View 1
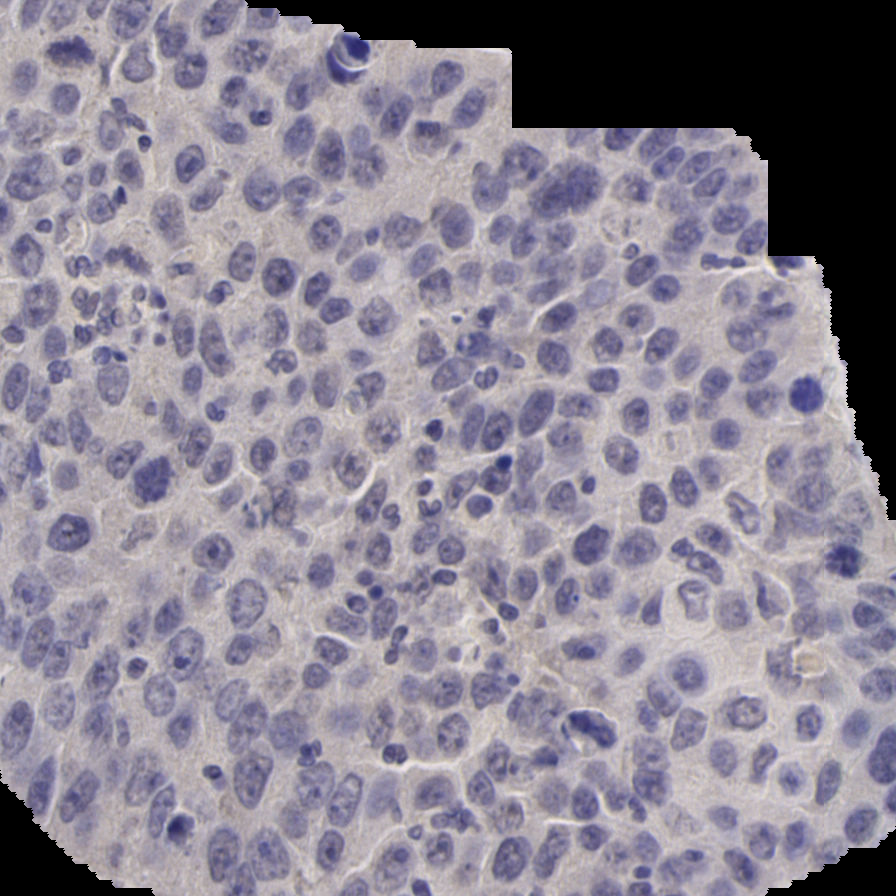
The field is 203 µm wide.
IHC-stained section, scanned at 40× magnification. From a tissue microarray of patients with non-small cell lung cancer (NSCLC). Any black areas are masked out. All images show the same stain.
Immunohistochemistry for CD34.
The field consists mainly of tumor cells.
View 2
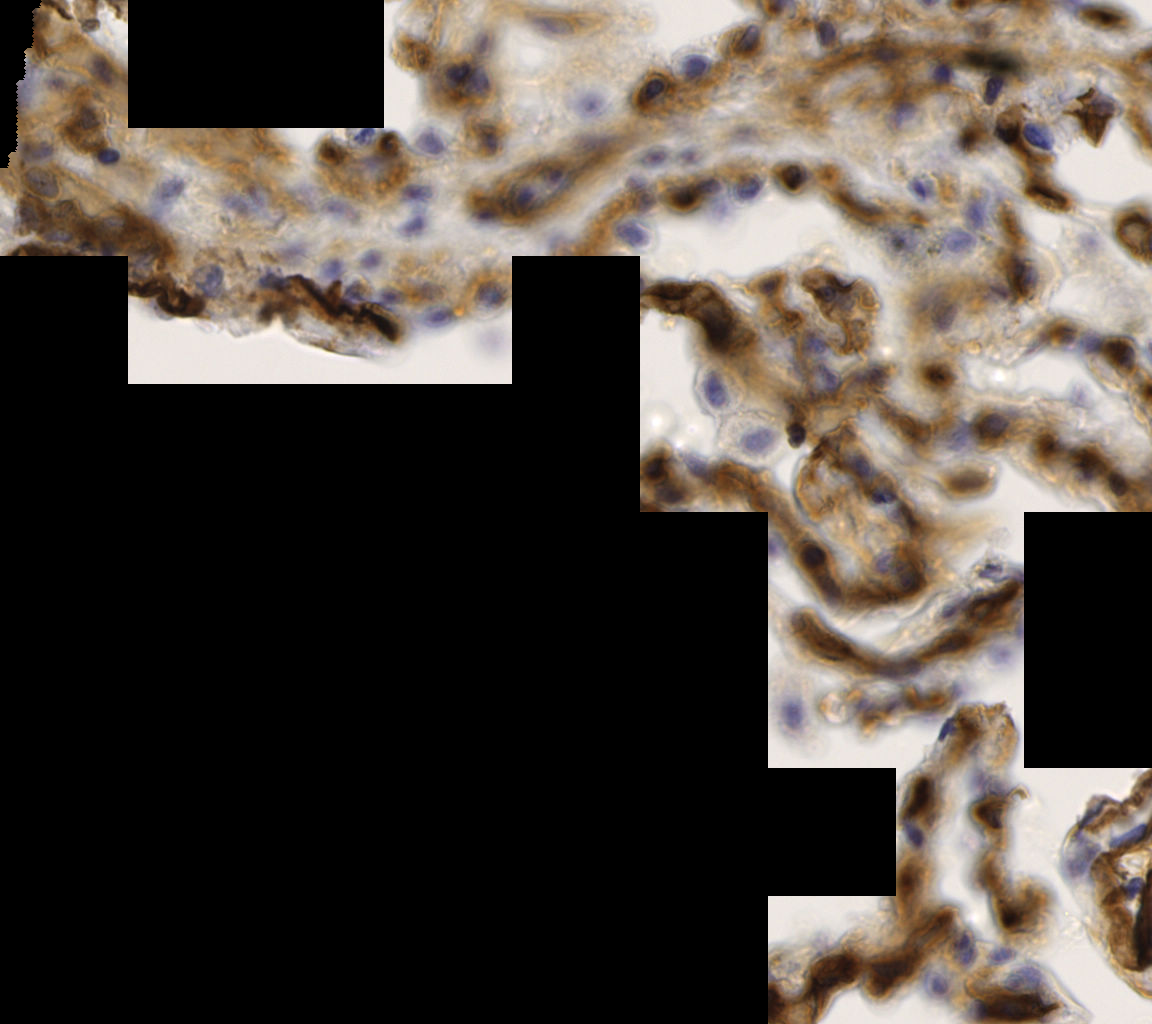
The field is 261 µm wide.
Alveolar tissue.
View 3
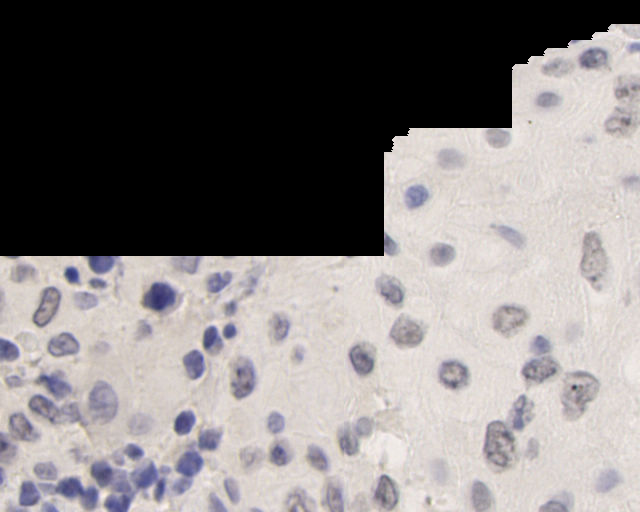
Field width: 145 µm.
The region was marked as tumor cells.